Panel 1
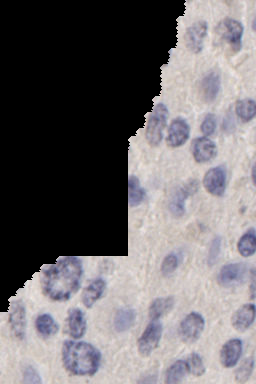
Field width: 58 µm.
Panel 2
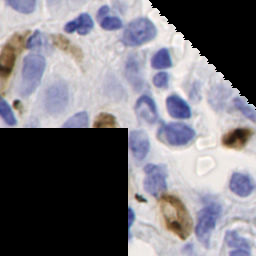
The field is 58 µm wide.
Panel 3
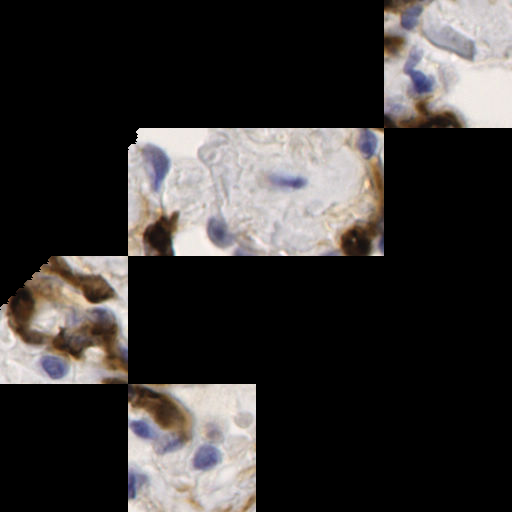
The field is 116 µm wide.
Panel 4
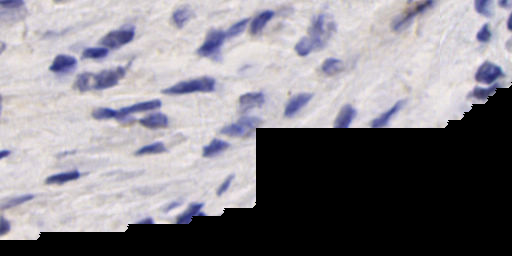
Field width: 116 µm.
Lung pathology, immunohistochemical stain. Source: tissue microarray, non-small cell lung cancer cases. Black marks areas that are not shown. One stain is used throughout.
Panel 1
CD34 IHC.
The field consists mainly of tumor.
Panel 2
Alveolar tissue.
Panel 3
Predominantly alveolar tissue.
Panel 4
Stroma.